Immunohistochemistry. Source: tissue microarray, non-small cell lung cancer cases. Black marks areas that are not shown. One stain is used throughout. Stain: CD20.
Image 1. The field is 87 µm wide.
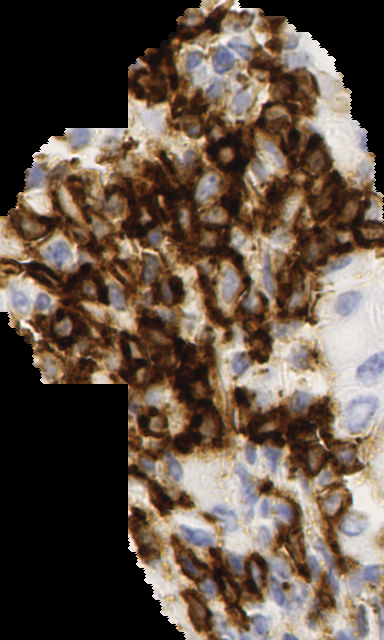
The region was marked as immune cells.
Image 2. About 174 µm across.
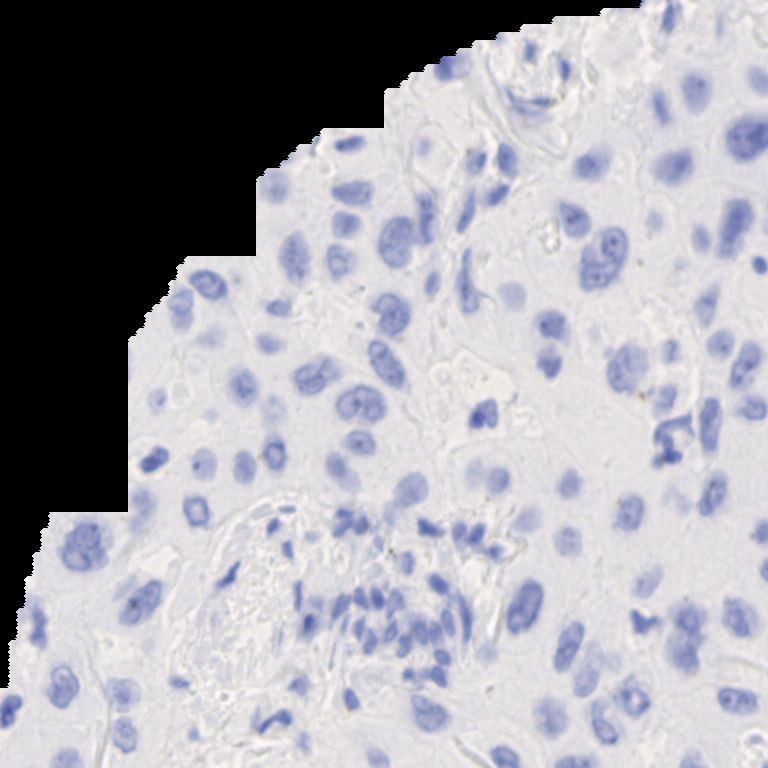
The region was marked as tumor cells.
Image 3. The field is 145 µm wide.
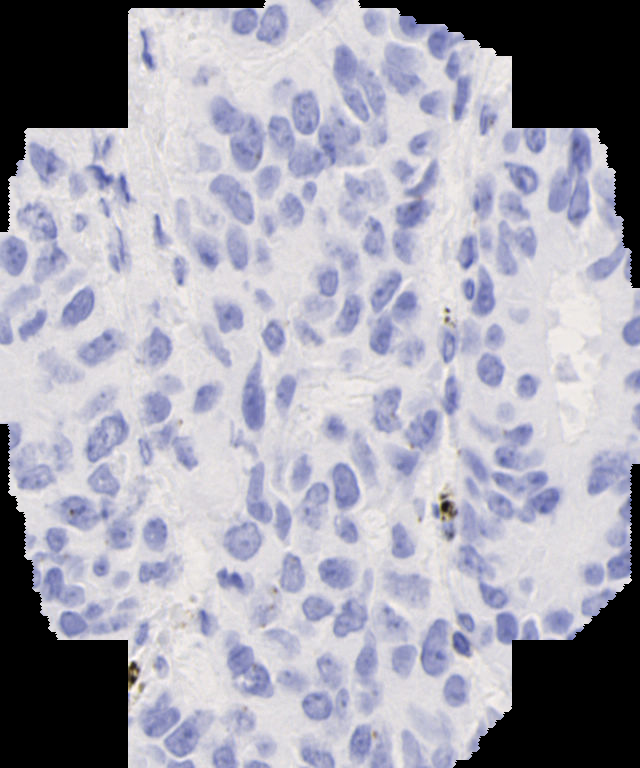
Tissue type: tumor cells.
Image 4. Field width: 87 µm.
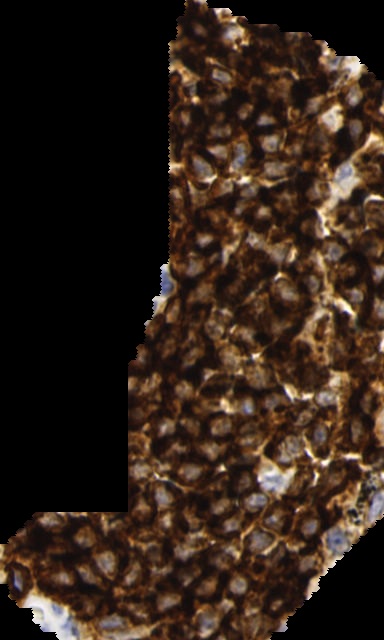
Immune cells.
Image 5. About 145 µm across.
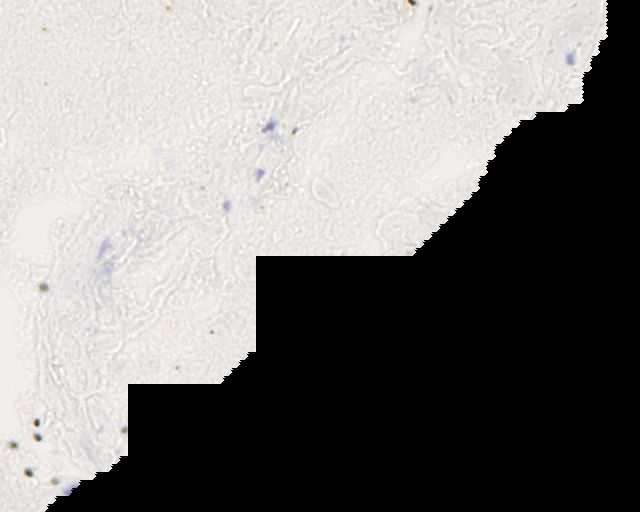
This field shows necrotic tissue.
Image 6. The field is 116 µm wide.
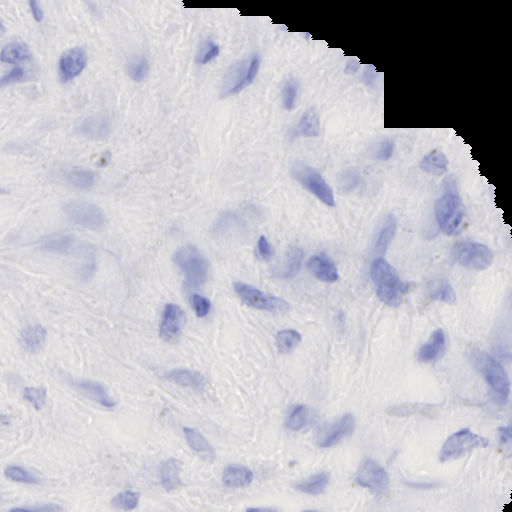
Tissue type: stromal tissue.